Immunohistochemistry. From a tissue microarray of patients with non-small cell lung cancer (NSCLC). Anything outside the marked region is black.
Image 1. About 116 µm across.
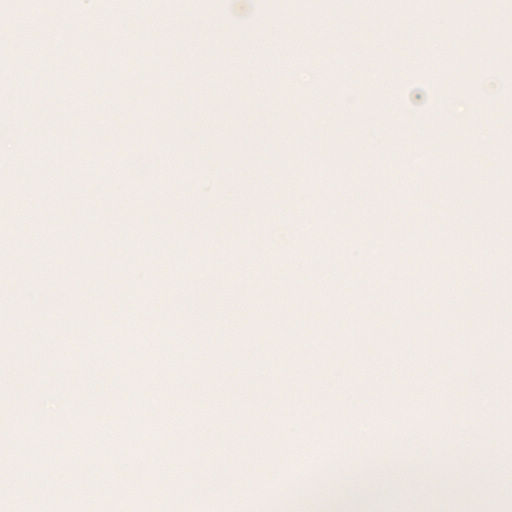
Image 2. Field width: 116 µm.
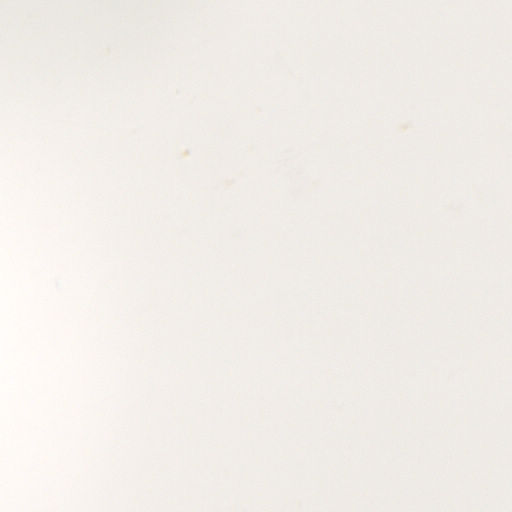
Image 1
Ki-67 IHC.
Tissue type: background.
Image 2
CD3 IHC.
Tissue type: background.